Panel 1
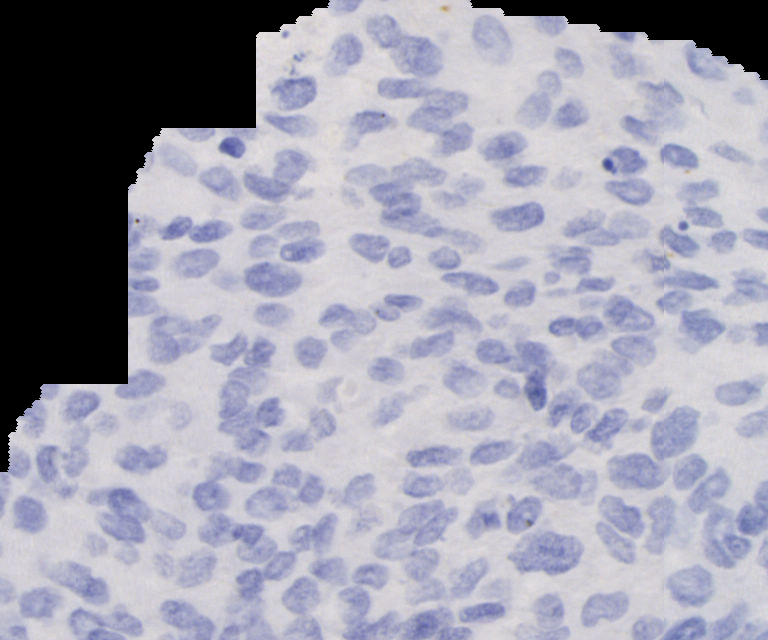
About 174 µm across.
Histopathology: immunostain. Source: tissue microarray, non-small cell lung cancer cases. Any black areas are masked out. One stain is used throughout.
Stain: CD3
Tissue: tumor
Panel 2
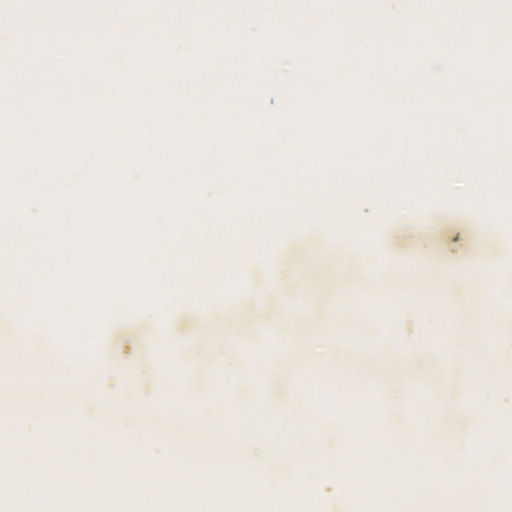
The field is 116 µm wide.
Tissue: background
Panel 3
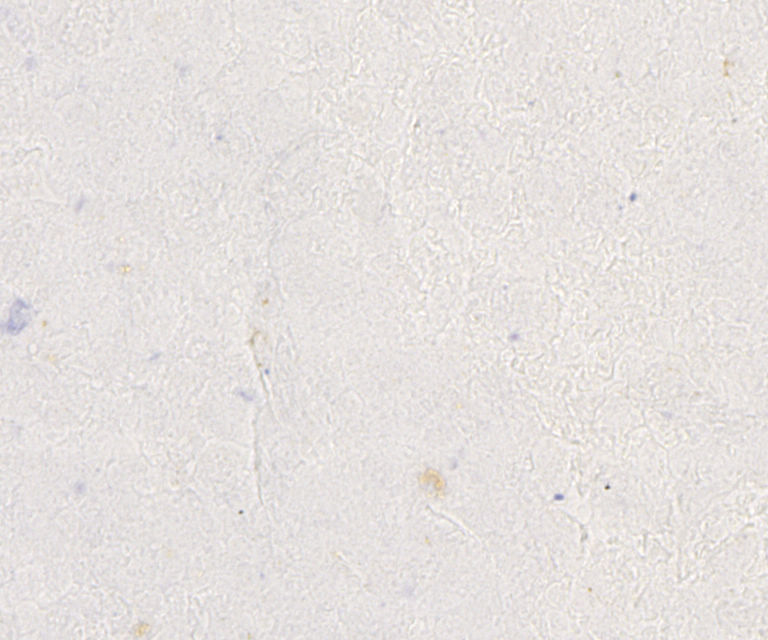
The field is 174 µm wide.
Tissue: necrosis